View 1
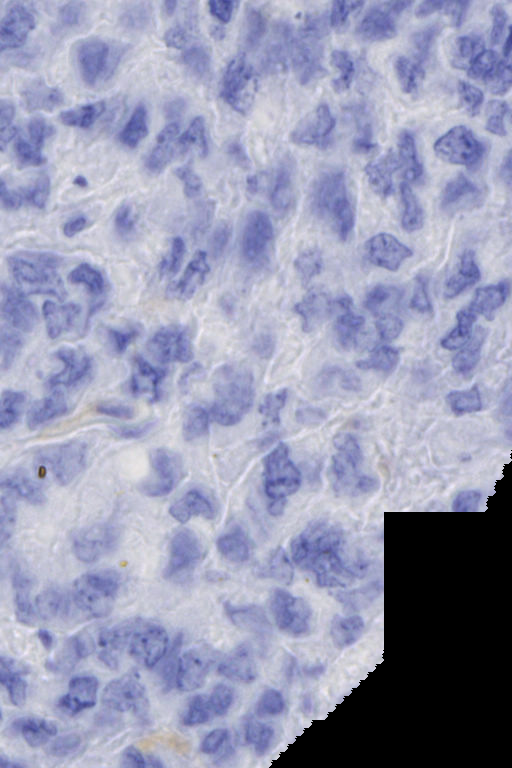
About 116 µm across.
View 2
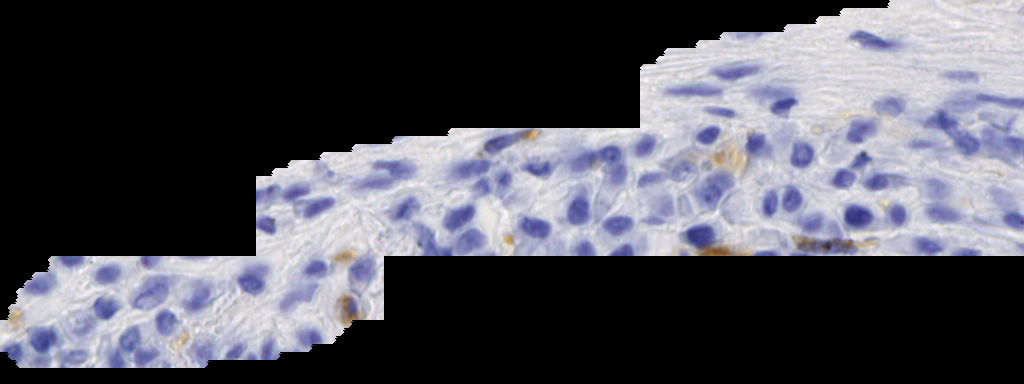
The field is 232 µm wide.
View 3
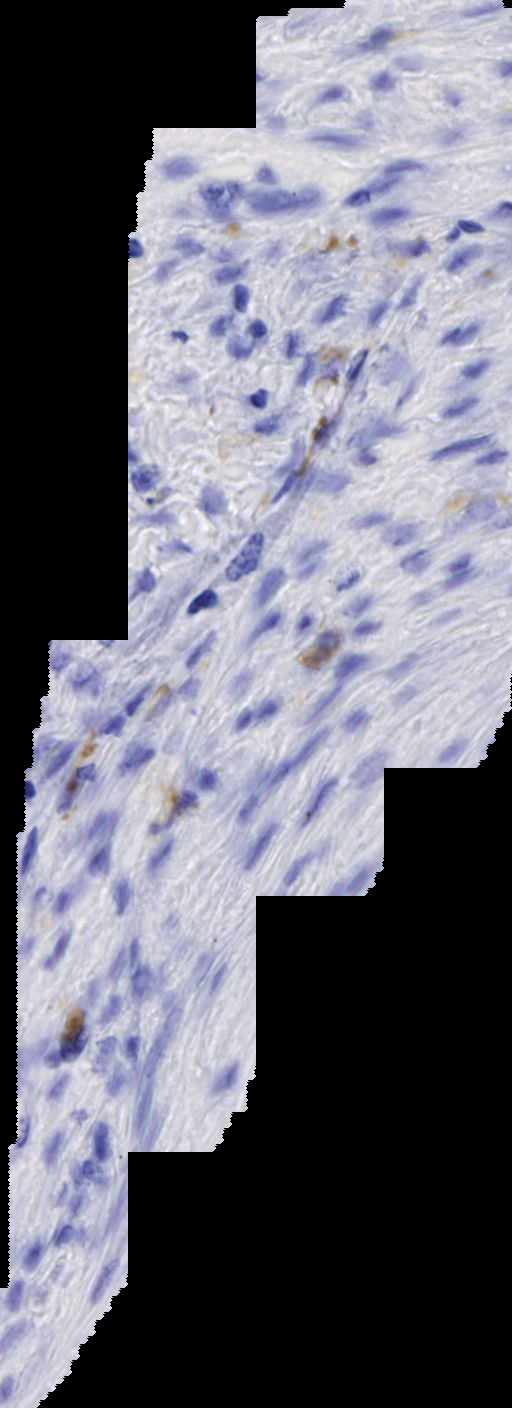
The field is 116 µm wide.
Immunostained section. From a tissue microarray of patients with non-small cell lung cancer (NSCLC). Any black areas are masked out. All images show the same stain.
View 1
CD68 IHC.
Predominantly tumor tissue.
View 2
Tissue type: stromal tissue.
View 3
The field consists mainly of stromal tissue.